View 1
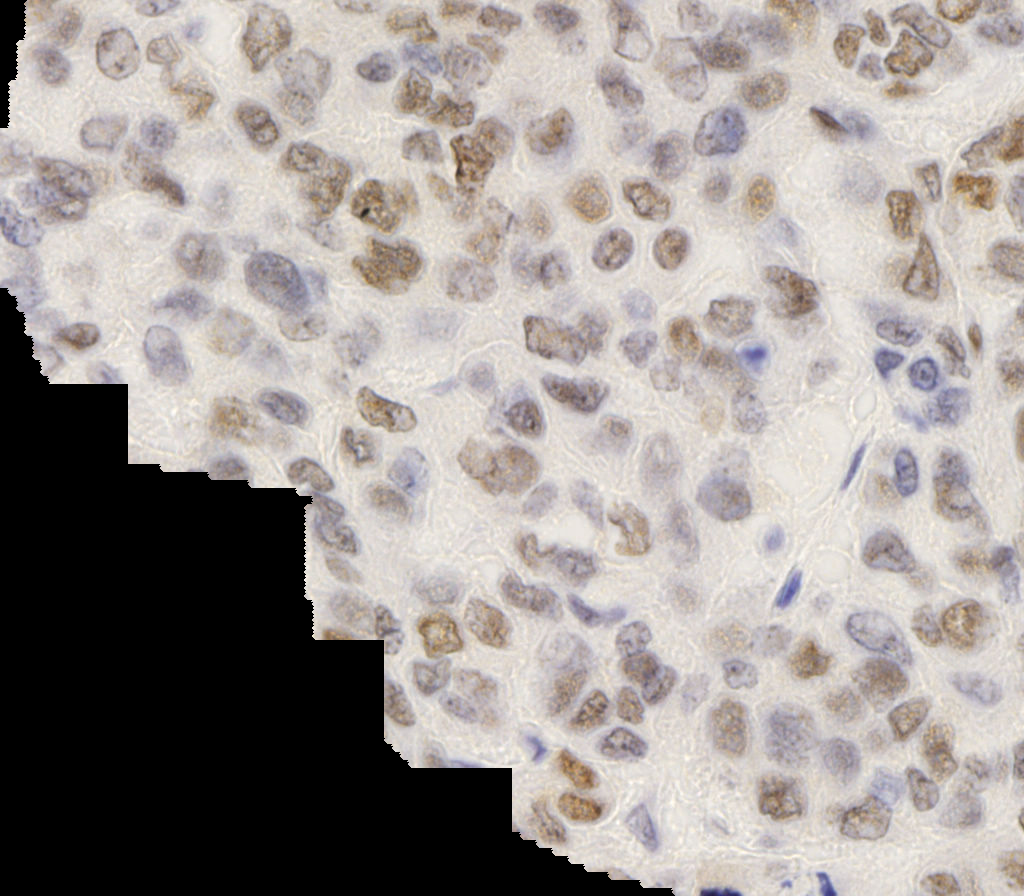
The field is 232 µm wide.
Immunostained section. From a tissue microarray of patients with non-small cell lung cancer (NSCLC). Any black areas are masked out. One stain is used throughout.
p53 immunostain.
Tissue type: tumor tissue.
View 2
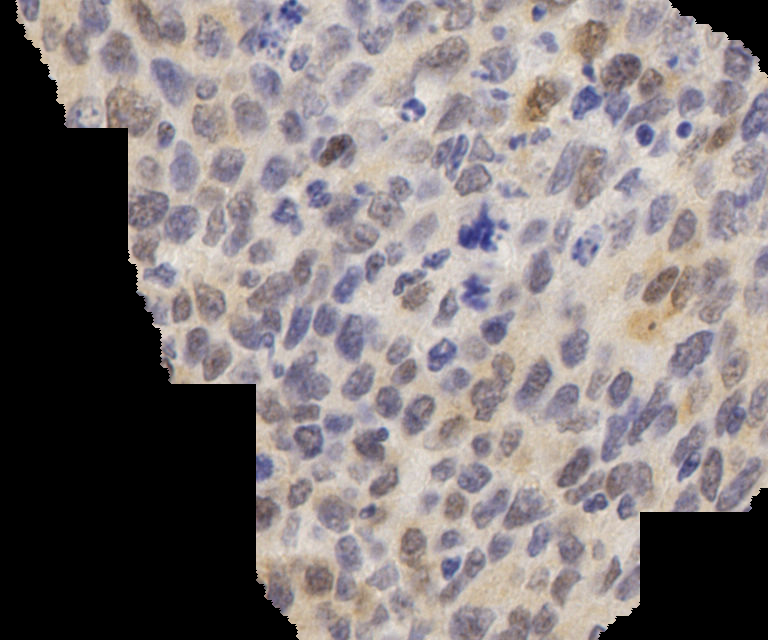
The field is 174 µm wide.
Predominantly tumor tissue.
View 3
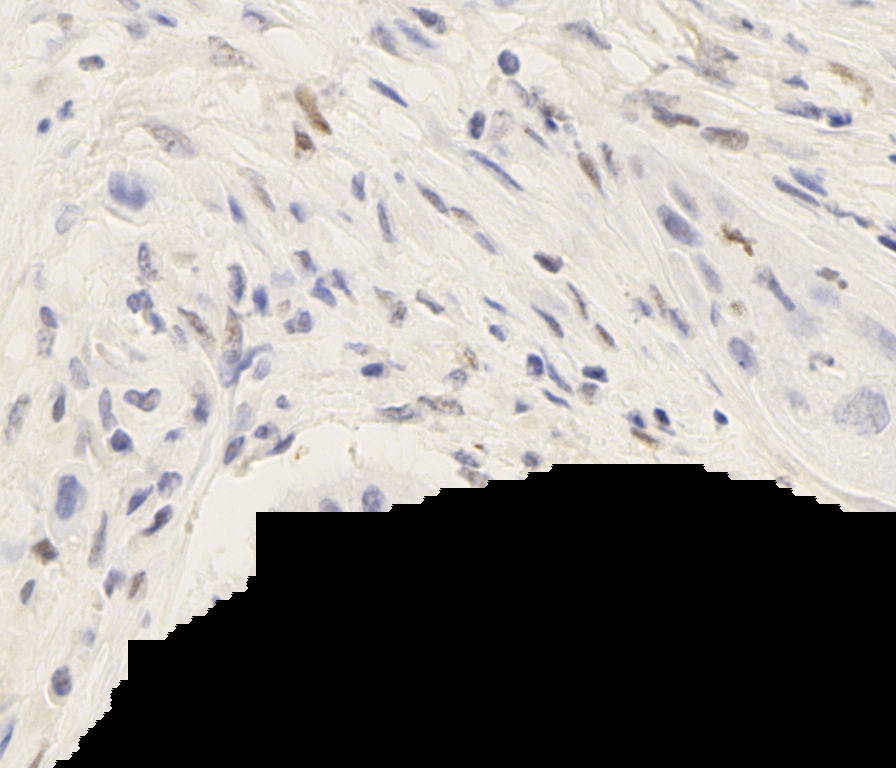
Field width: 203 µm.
Tissue type: stroma.
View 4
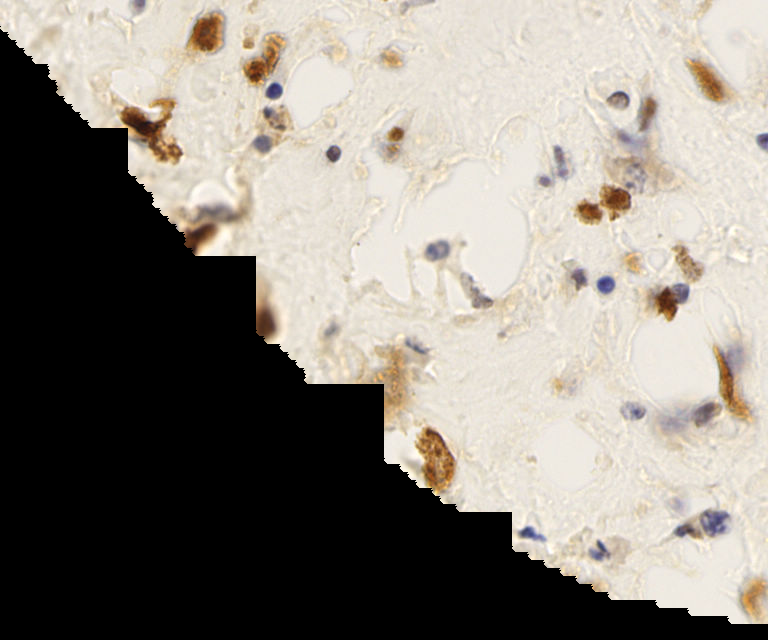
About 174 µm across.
The region was marked as stroma.